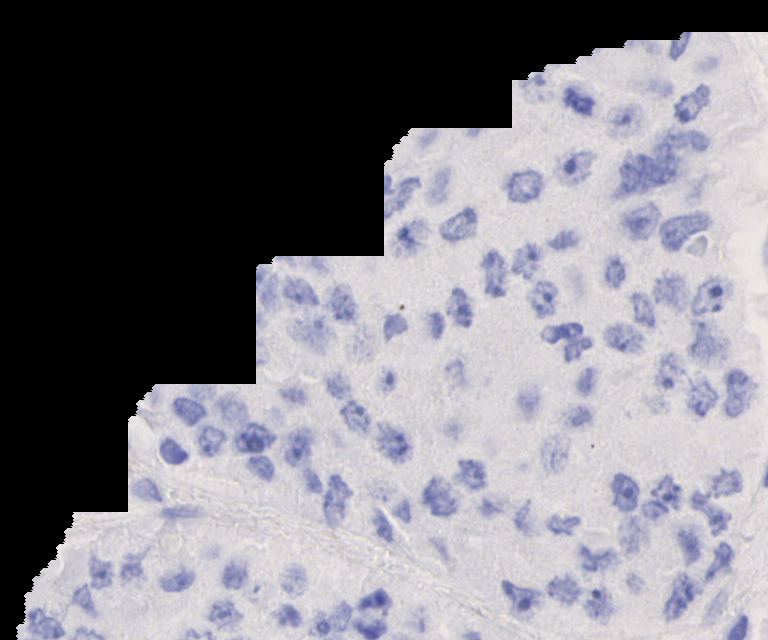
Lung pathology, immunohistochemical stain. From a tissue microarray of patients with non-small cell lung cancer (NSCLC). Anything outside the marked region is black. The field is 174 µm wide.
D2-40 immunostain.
{"tissue": "tumor"}